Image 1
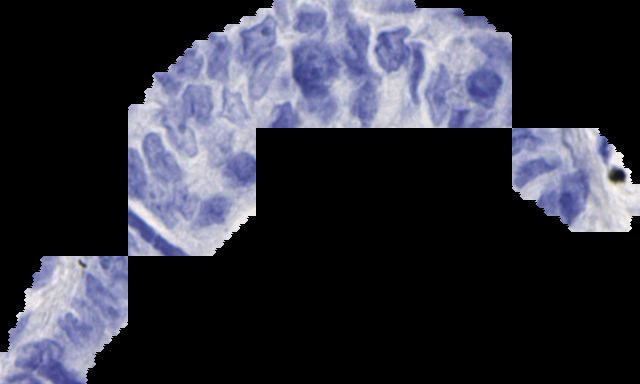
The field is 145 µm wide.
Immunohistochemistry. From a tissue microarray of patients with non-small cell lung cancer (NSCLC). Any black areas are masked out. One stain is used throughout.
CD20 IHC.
The field consists mainly of tumor tissue.
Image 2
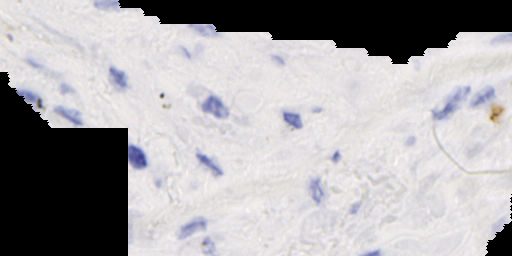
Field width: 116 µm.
Predominantly stroma.
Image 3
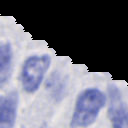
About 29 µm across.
Predominantly tumor tissue.